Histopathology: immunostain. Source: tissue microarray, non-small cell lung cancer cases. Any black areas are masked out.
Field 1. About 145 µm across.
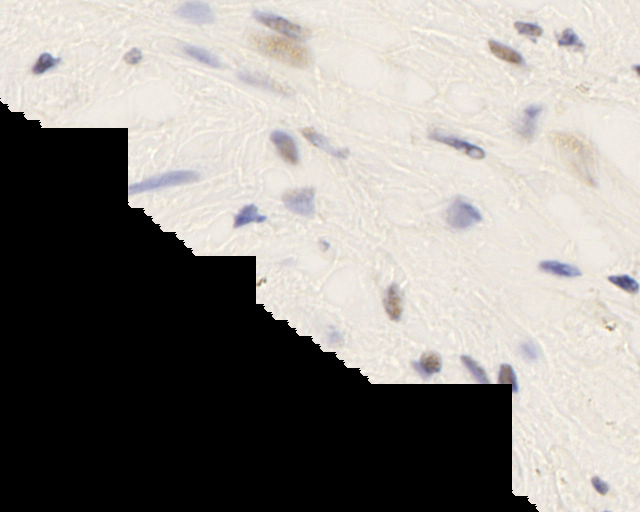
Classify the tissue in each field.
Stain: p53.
Stroma.
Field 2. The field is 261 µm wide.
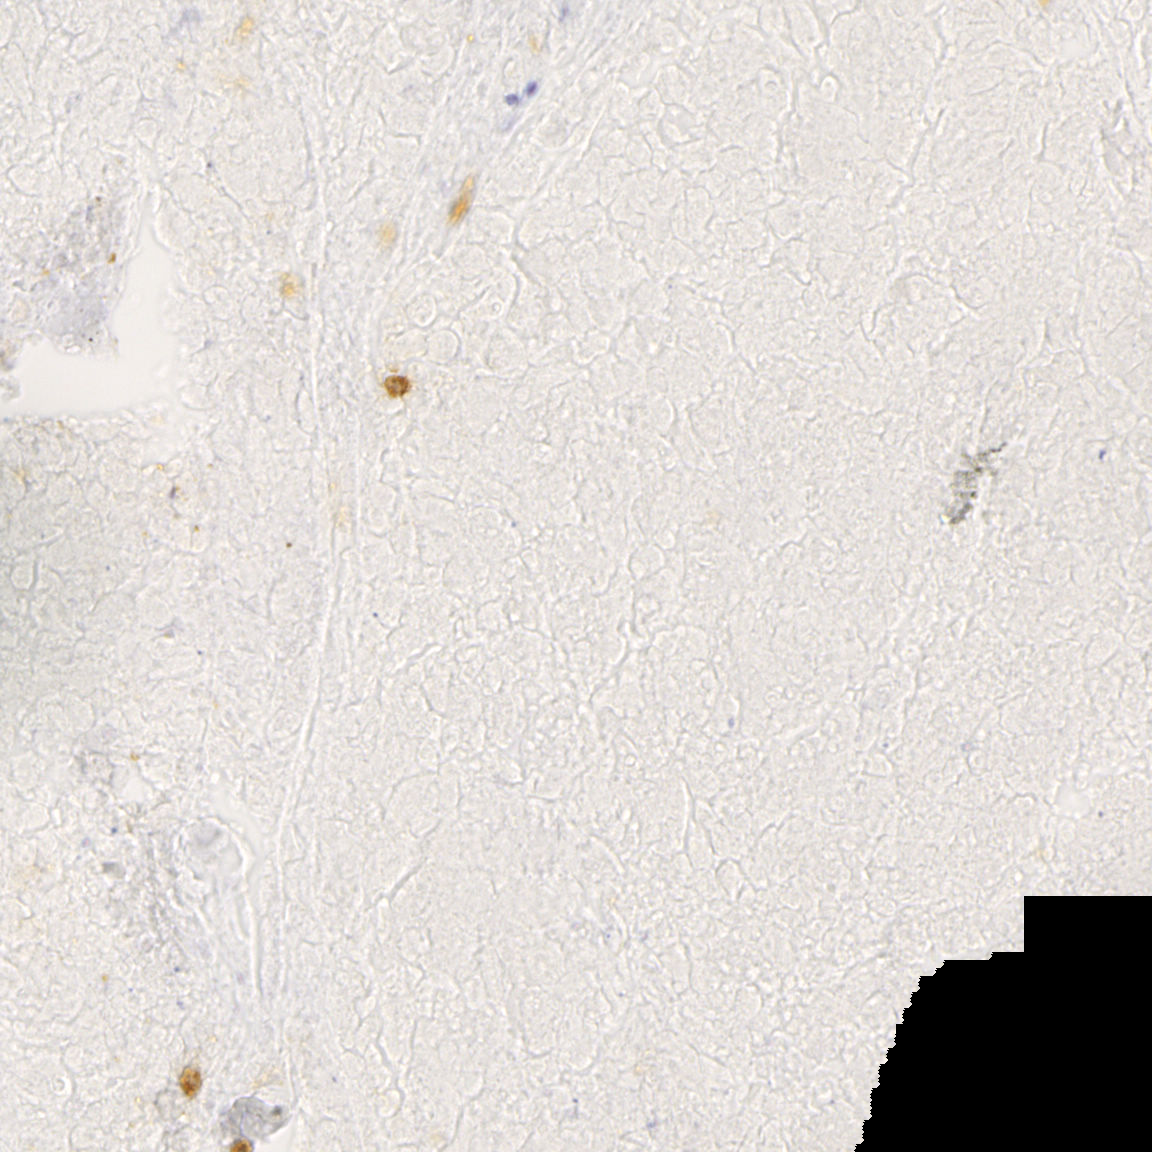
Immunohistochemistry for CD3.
Necrotic tissue.